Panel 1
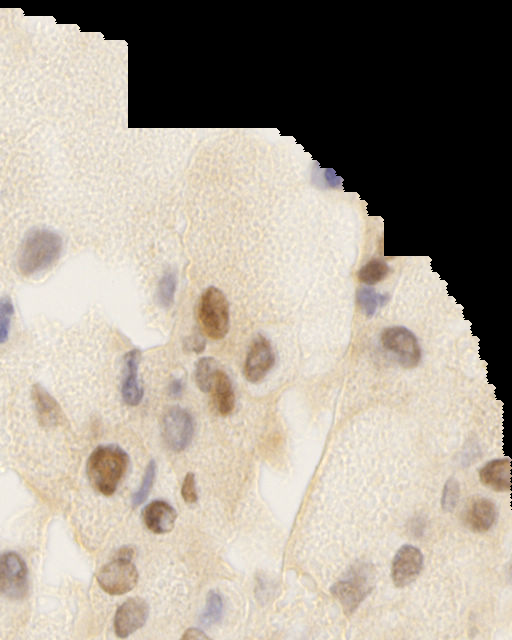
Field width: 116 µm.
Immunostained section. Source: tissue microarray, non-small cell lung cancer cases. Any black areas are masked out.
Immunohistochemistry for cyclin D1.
This field shows tumor.
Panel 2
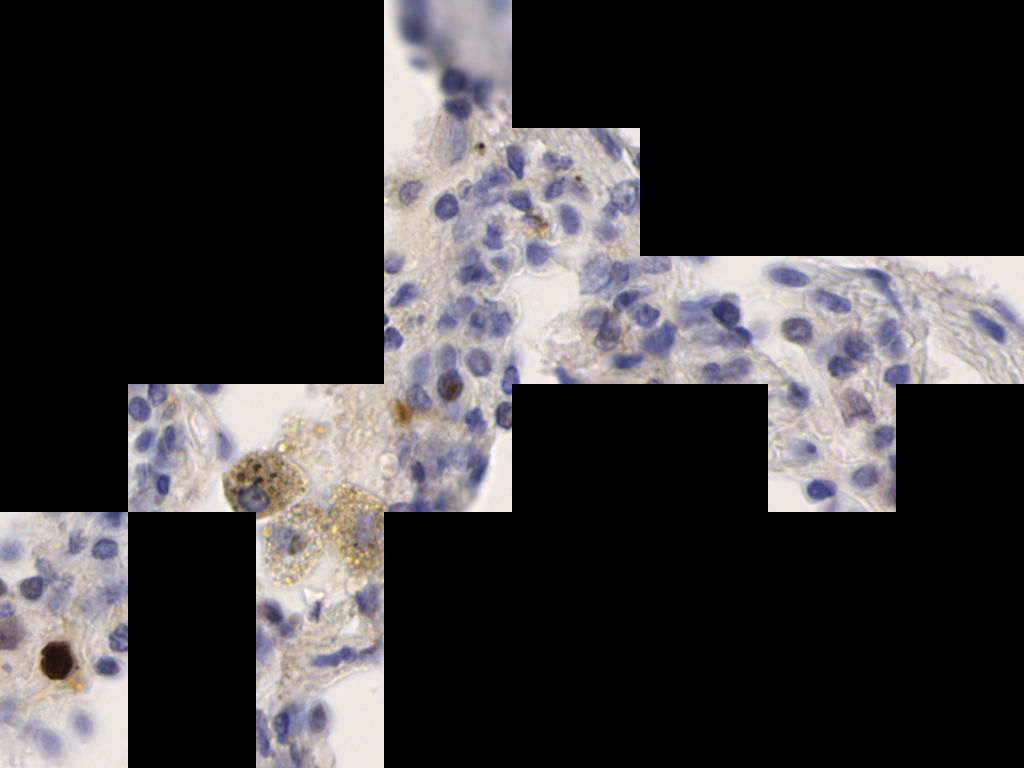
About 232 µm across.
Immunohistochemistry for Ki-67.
The region was marked as alveoli.
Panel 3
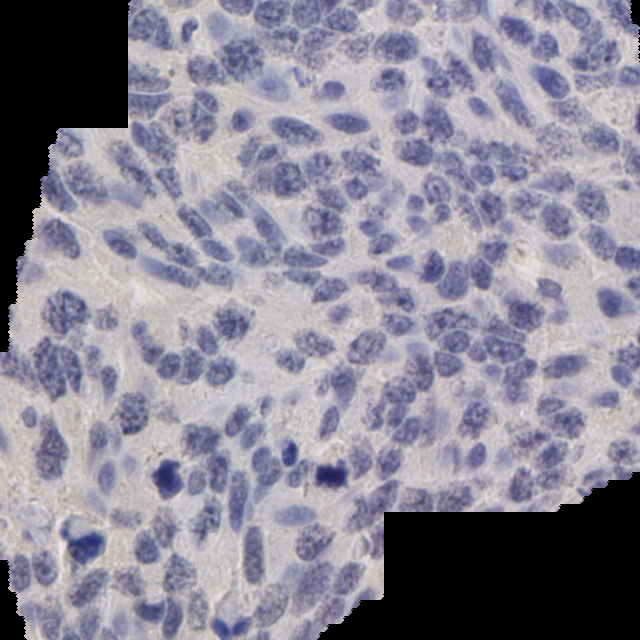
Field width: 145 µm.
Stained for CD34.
The field consists mainly of tumor.